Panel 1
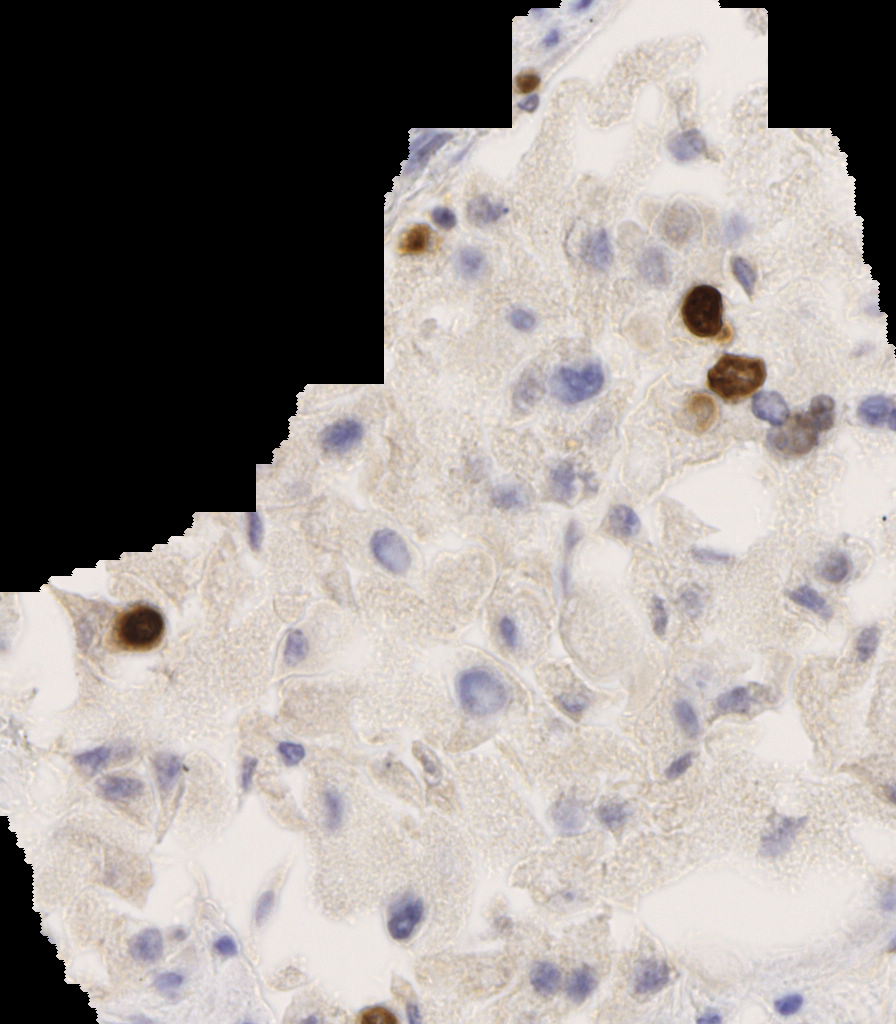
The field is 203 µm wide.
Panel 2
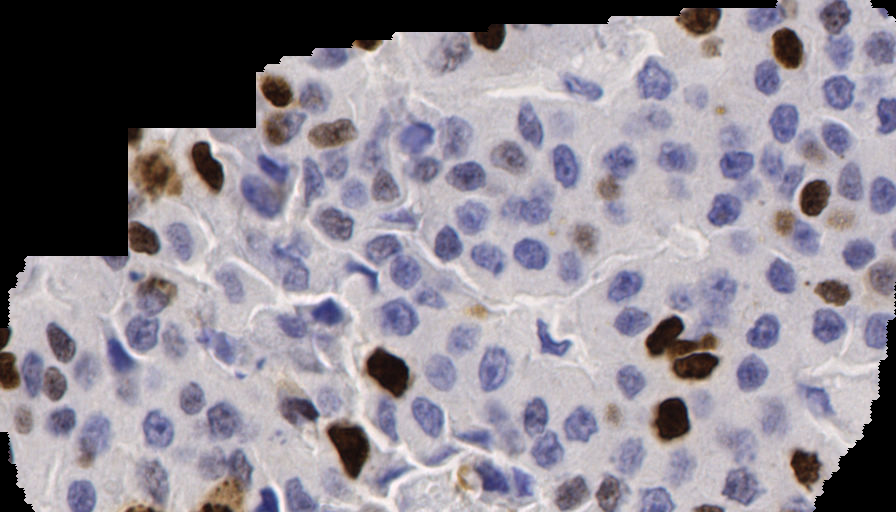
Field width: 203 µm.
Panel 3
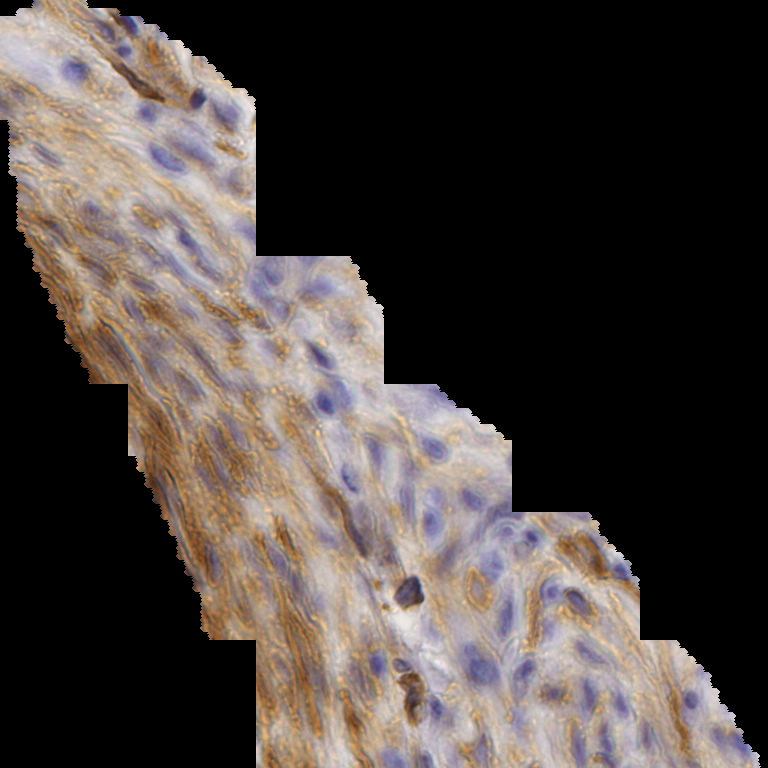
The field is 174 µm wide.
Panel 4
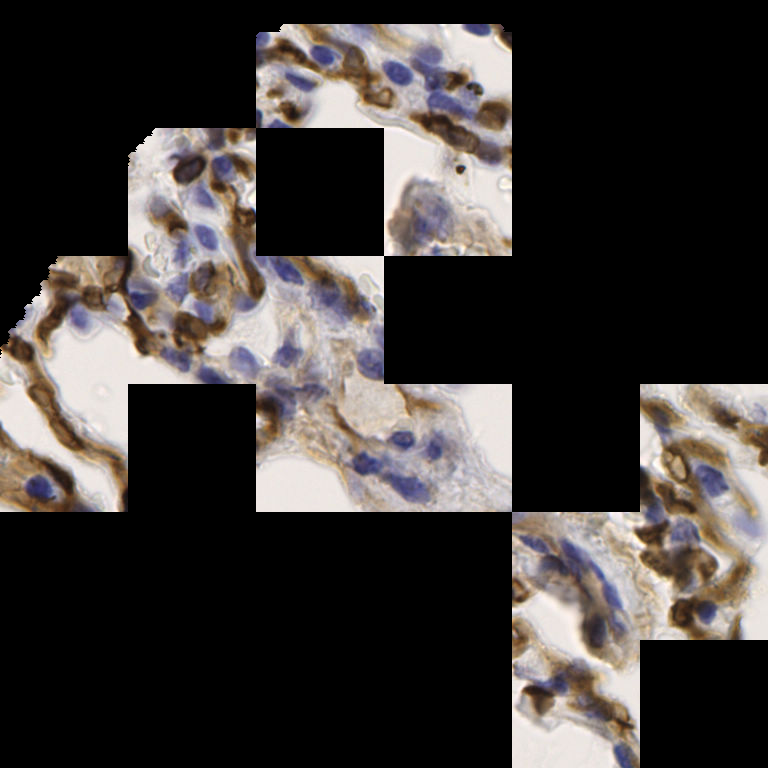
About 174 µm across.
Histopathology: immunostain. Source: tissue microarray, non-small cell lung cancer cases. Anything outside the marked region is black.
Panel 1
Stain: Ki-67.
Tissue type: tumor.
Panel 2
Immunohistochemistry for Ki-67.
Predominantly tumor.
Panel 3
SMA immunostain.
The field consists mainly of stromal tissue.
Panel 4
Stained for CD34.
Alveolar tissue.